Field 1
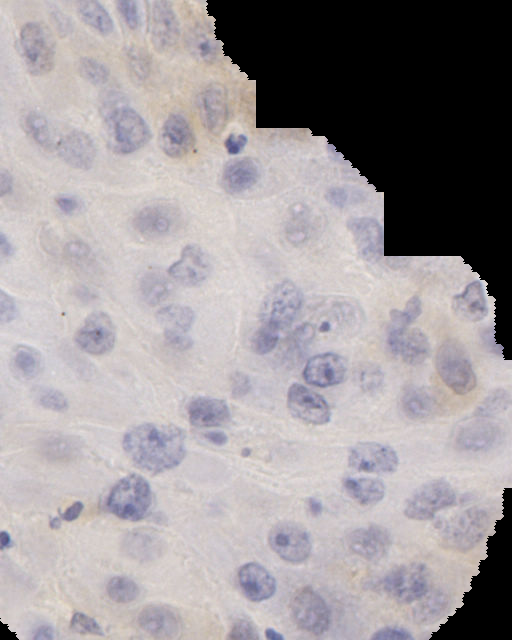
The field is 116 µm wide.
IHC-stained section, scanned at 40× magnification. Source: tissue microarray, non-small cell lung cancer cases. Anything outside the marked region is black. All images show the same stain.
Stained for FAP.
Predominantly tumor tissue.
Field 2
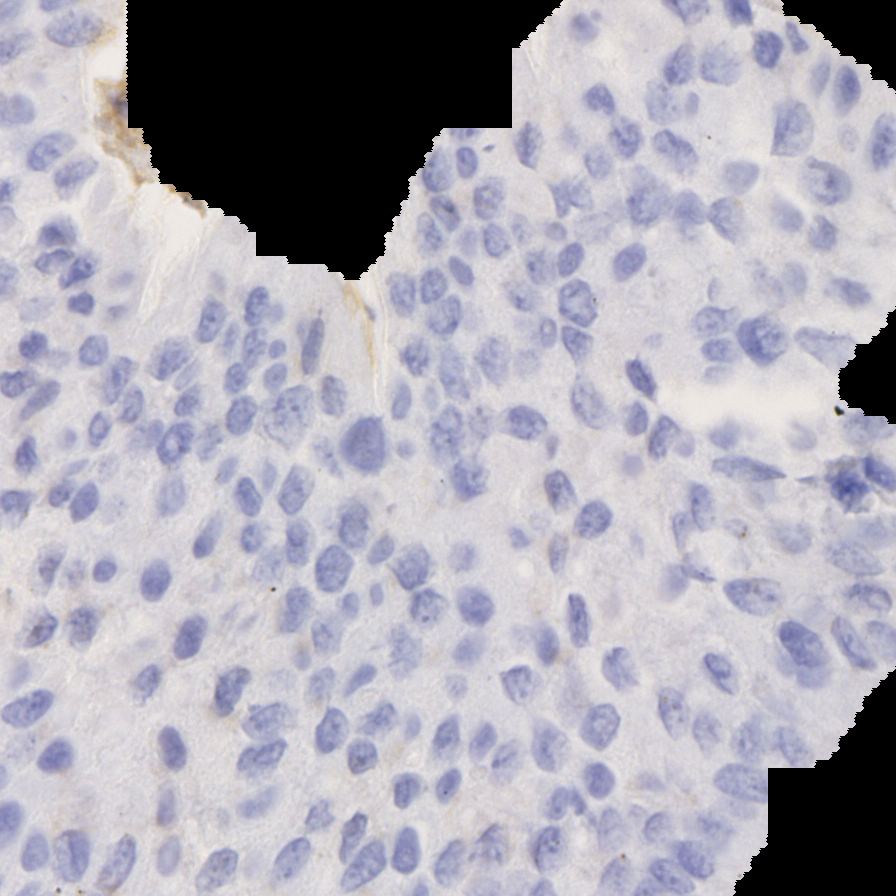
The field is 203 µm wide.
The region was marked as tumor tissue.
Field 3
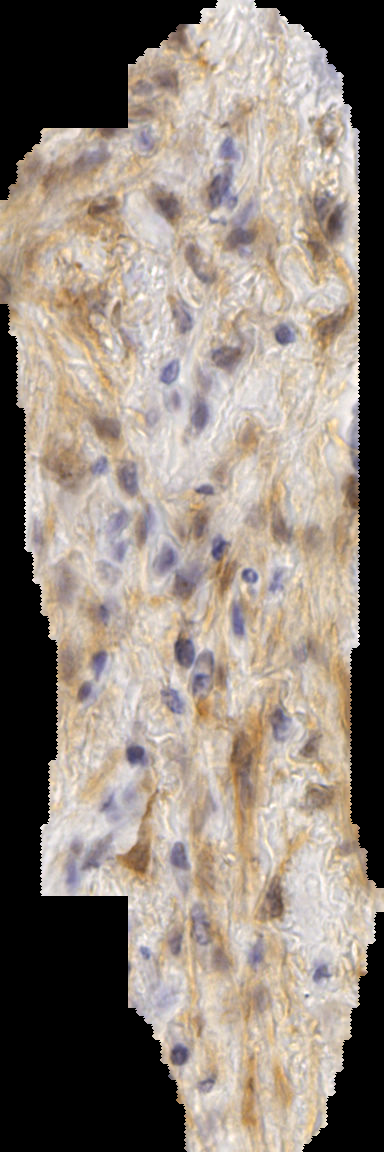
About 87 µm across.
This field shows stromal tissue.